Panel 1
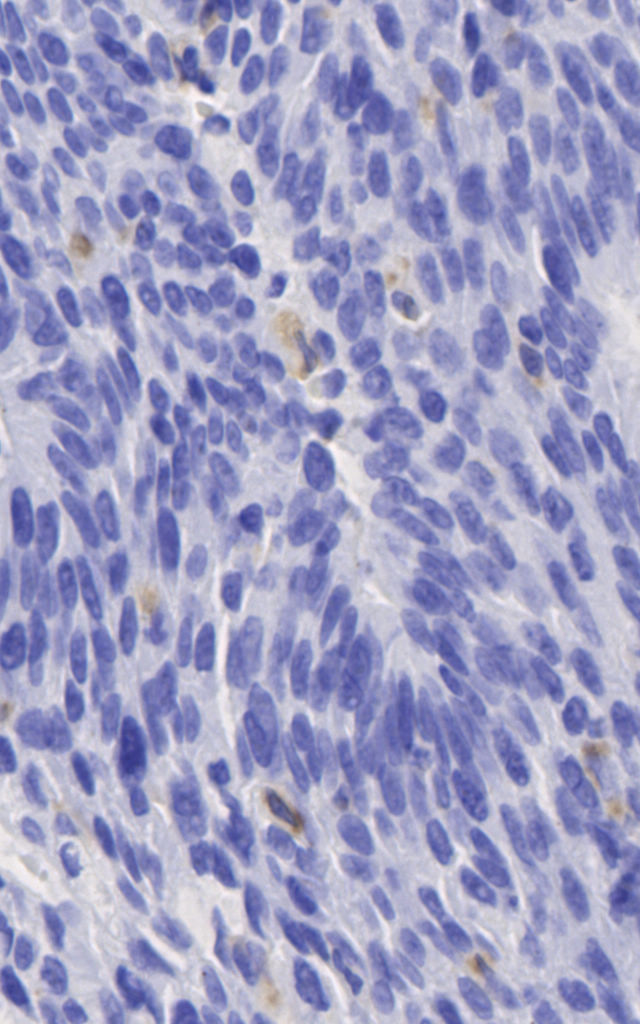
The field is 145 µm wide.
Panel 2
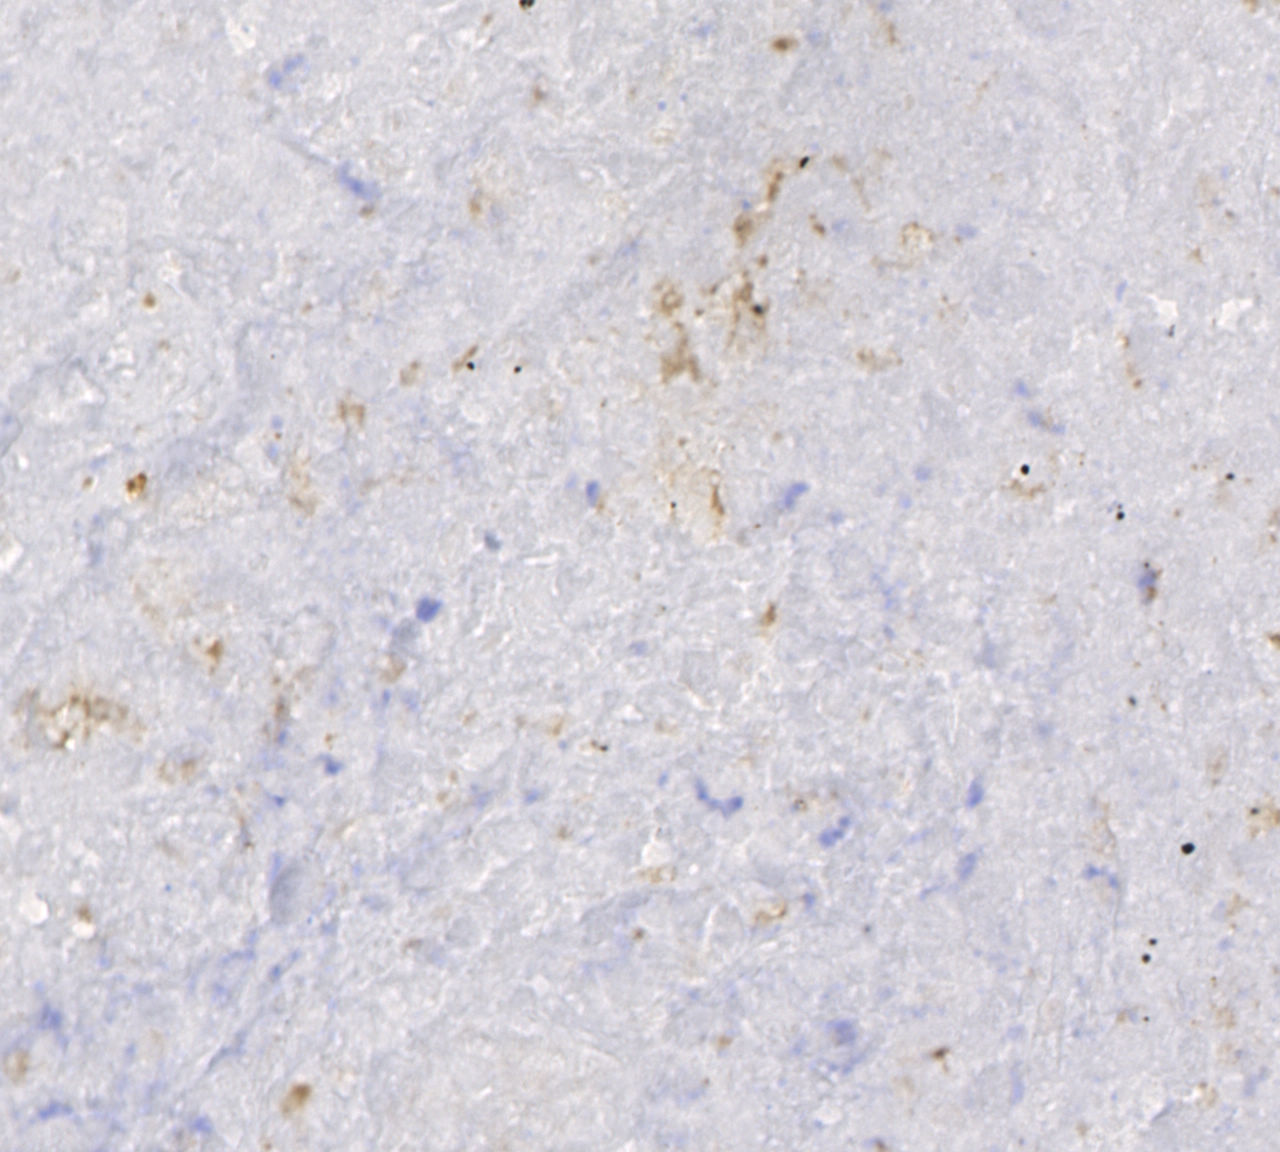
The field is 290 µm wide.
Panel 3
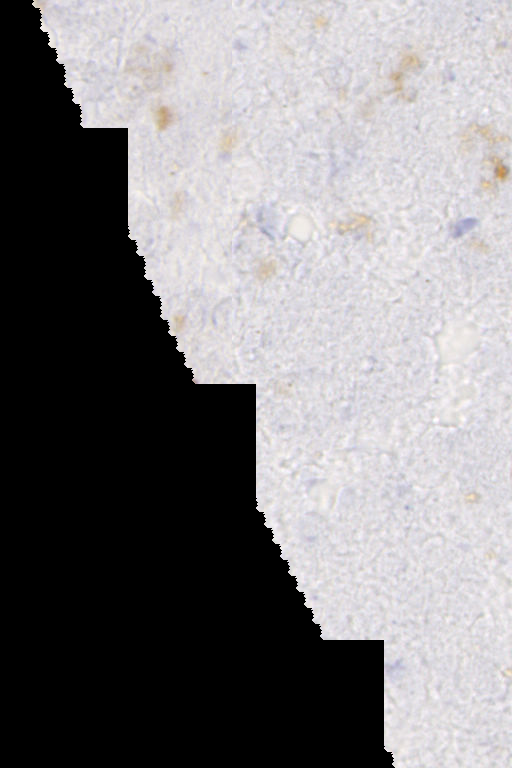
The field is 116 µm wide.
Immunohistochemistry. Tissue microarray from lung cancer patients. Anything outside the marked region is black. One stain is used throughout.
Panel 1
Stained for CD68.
The field consists mainly of tumor tissue.
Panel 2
This field shows necrotic tissue.
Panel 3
This field shows necrotic tissue.